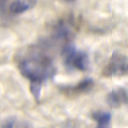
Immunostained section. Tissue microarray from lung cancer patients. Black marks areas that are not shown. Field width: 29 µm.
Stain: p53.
{"tissue": "alveoli"}